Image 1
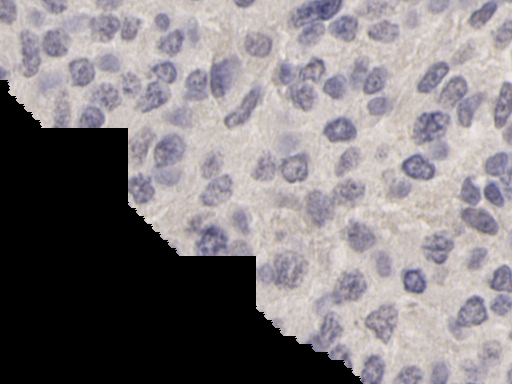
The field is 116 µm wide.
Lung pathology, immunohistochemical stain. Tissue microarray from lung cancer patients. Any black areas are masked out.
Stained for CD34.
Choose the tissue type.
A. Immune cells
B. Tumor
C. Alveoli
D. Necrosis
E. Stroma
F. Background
B. Tumor
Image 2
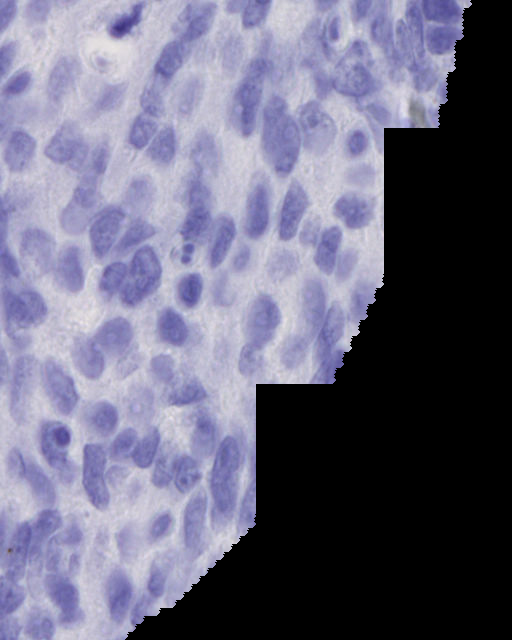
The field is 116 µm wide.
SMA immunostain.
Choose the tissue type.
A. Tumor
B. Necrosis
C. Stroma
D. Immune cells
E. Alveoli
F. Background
A. Tumor